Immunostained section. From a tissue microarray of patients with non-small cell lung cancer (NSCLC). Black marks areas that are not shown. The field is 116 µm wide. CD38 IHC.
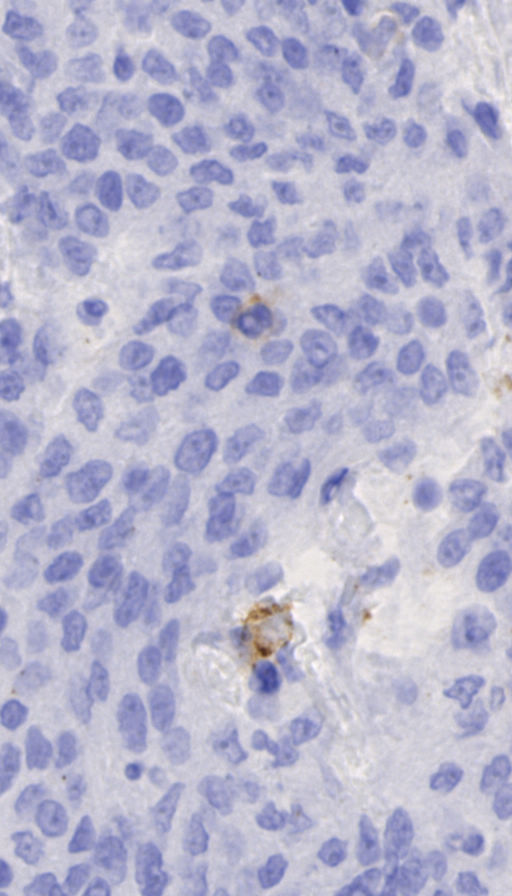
The region was marked as tumor tissue.